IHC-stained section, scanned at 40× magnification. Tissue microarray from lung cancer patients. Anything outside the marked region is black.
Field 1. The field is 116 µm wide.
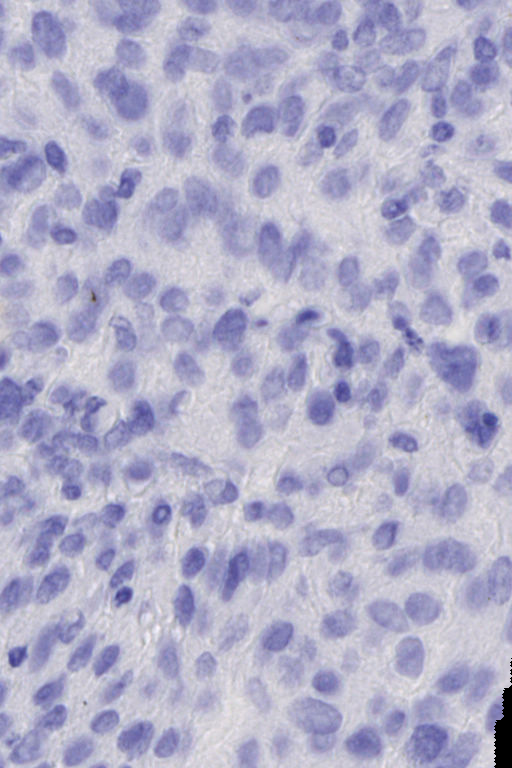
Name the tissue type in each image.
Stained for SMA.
Tumor.
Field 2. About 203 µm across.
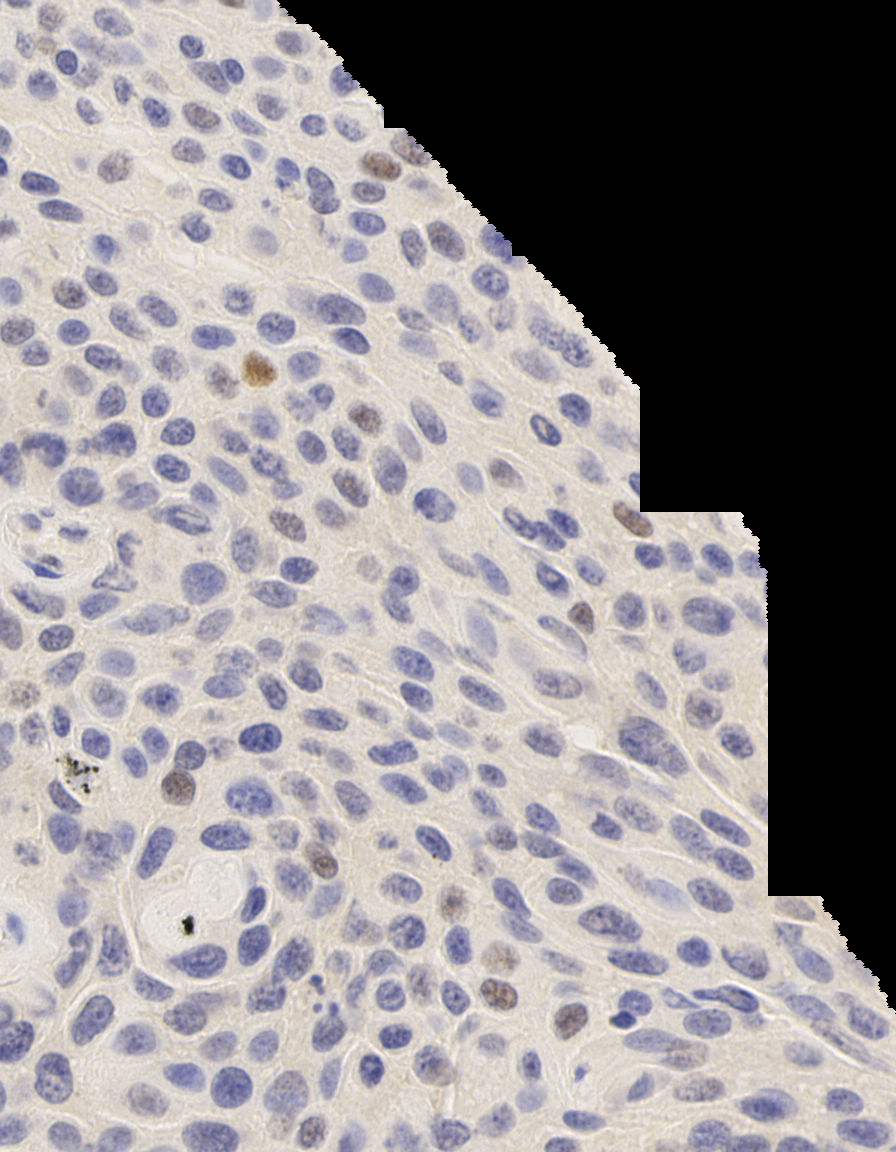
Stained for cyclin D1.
Tumor.